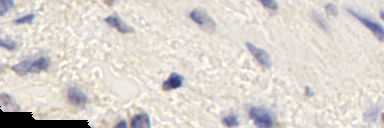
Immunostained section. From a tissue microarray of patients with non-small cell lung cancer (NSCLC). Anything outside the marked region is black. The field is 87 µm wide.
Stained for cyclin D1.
The region was marked as stroma.